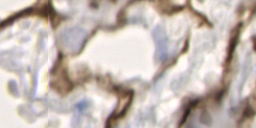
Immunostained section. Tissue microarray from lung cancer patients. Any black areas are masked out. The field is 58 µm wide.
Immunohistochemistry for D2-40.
This field shows alveolar tissue.